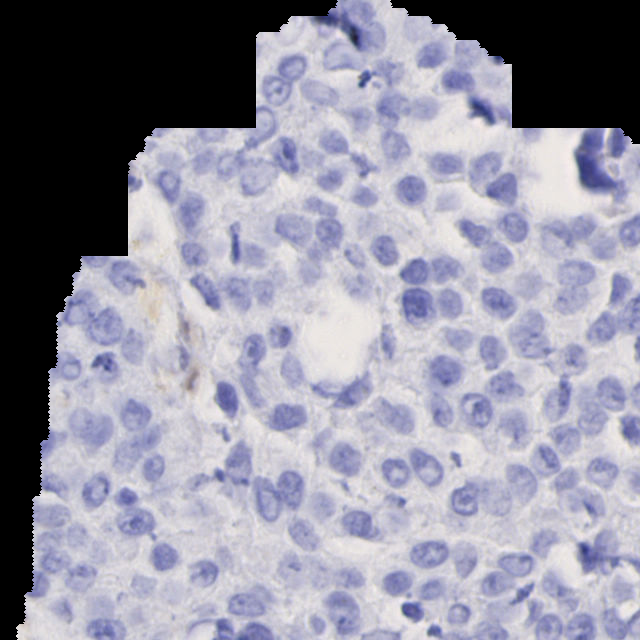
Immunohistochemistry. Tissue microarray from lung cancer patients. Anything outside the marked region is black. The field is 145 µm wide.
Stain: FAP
Tissue: tumor